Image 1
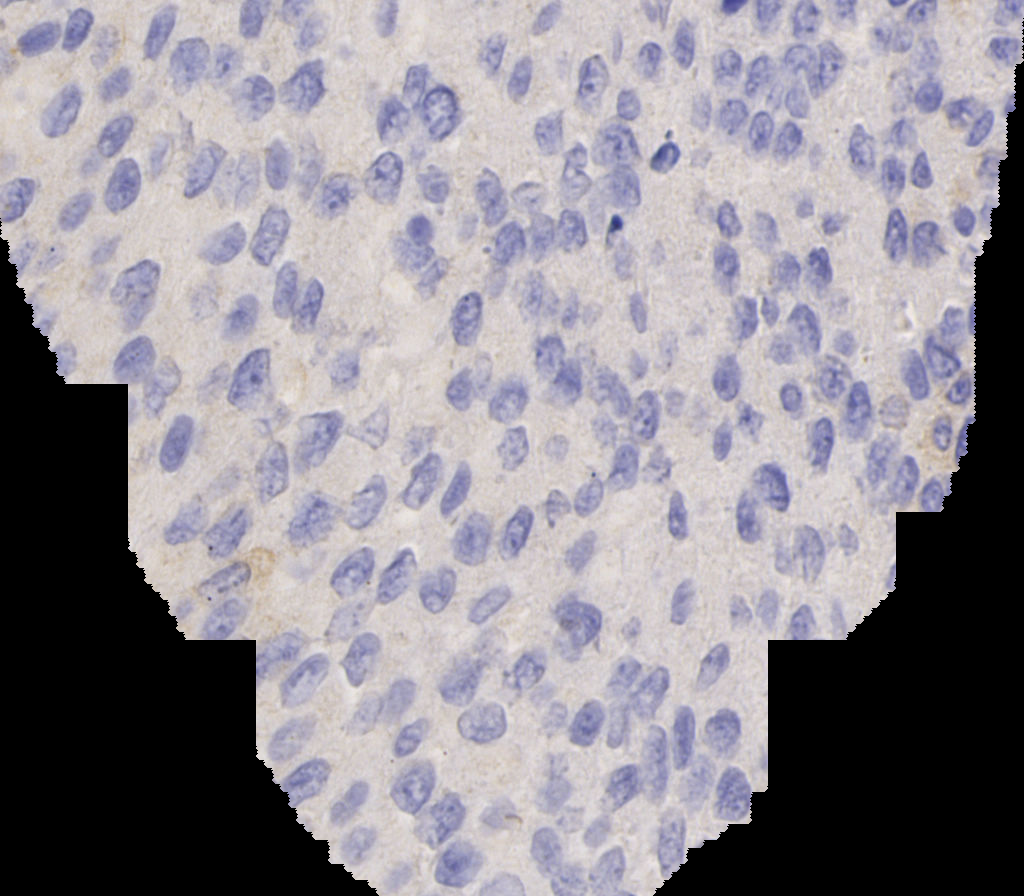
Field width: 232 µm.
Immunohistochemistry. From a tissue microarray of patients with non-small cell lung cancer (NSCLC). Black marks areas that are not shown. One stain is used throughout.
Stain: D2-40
Tissue: tumor
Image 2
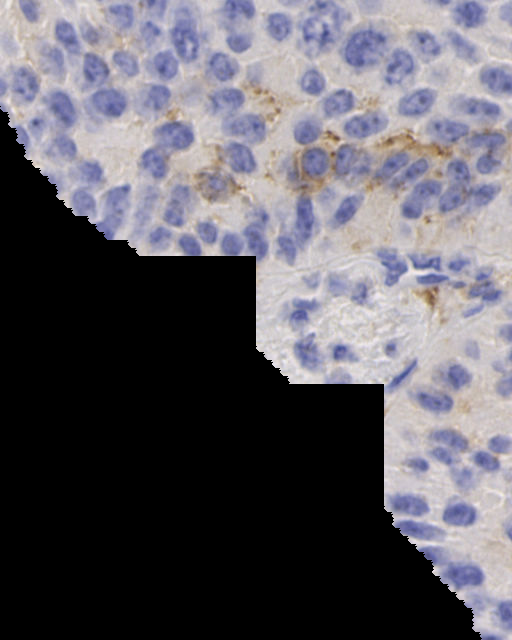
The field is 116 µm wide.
Tissue: tumor